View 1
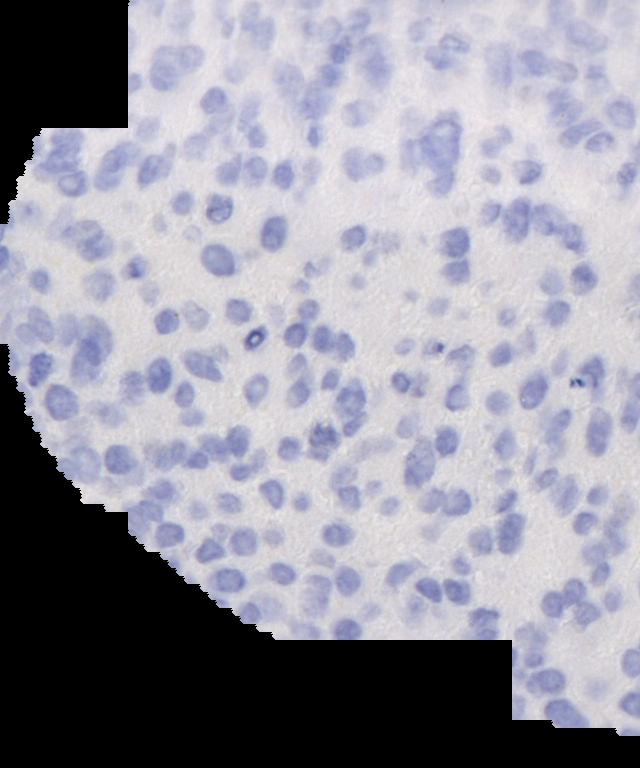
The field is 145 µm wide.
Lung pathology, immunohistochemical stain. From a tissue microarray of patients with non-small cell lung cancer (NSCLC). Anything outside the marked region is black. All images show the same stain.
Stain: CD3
Tissue: tumor
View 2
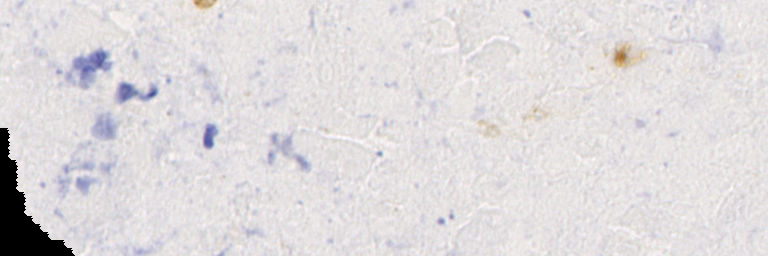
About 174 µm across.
Tissue: necrosis
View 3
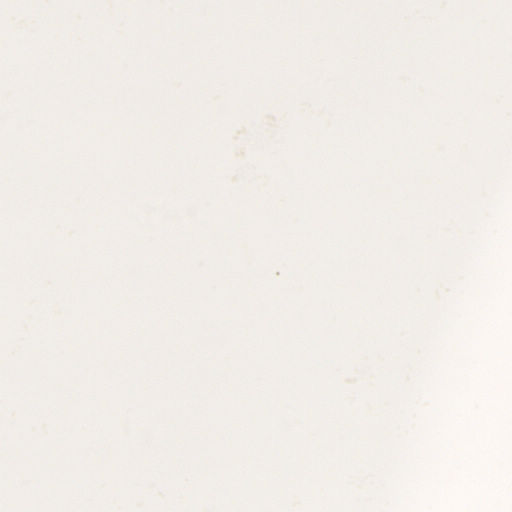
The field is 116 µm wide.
Tissue: background